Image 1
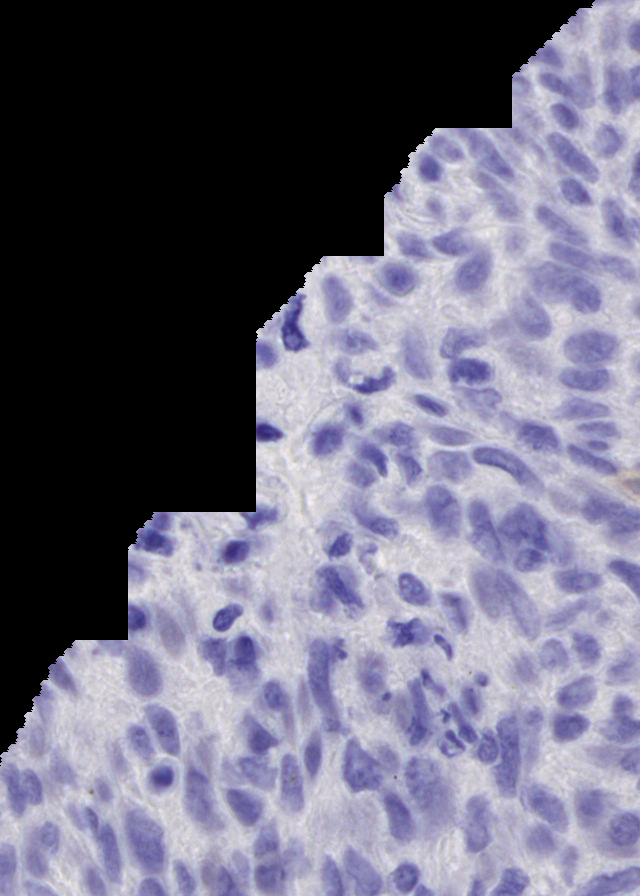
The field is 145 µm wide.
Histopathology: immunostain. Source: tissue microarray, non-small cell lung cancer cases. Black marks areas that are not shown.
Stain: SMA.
Predominantly tumor tissue.
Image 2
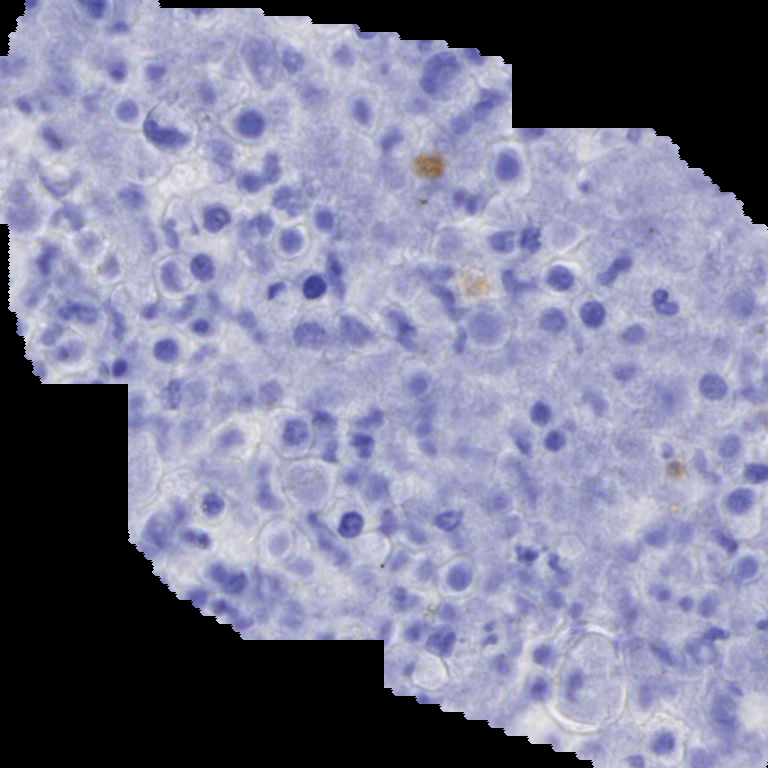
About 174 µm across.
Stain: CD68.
Tissue type: necrotic tissue.
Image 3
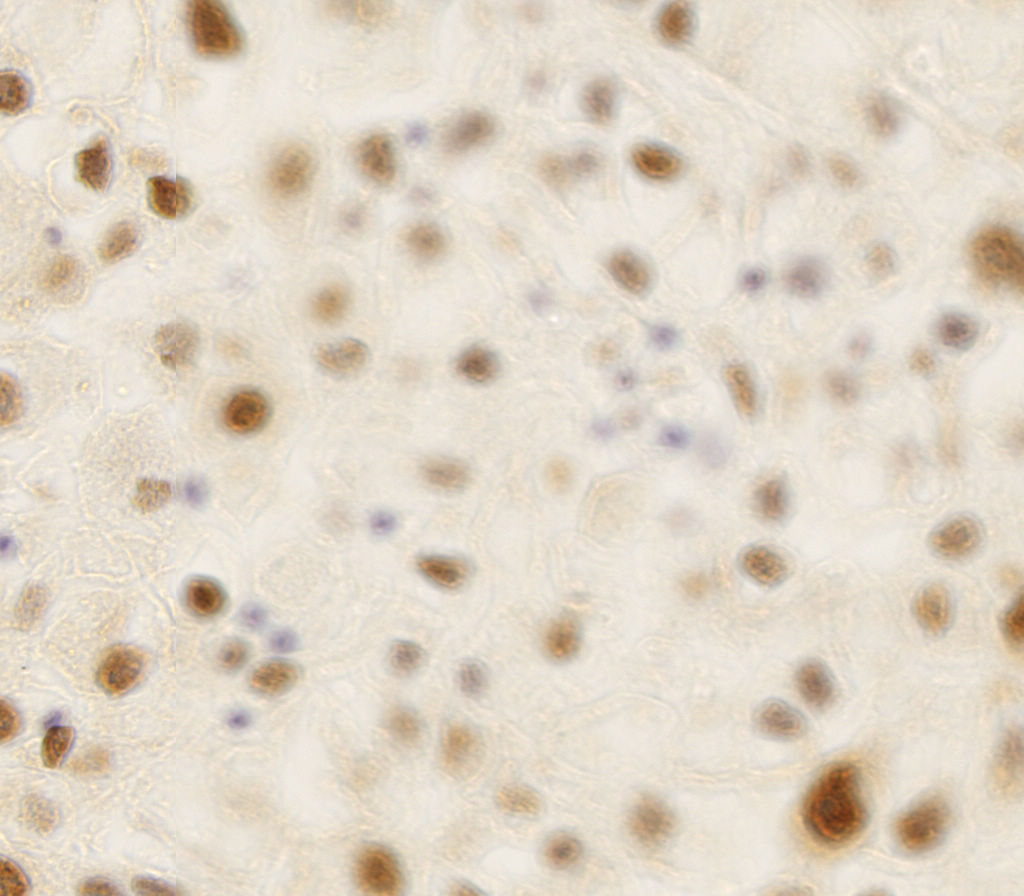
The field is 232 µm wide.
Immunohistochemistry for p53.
Tumor tissue.
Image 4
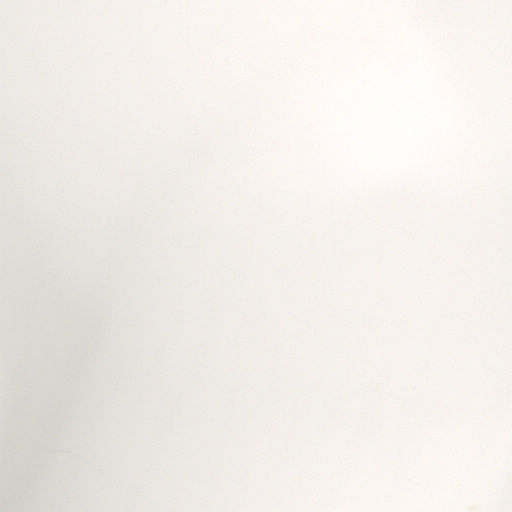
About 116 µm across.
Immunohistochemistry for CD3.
Tissue type: background.